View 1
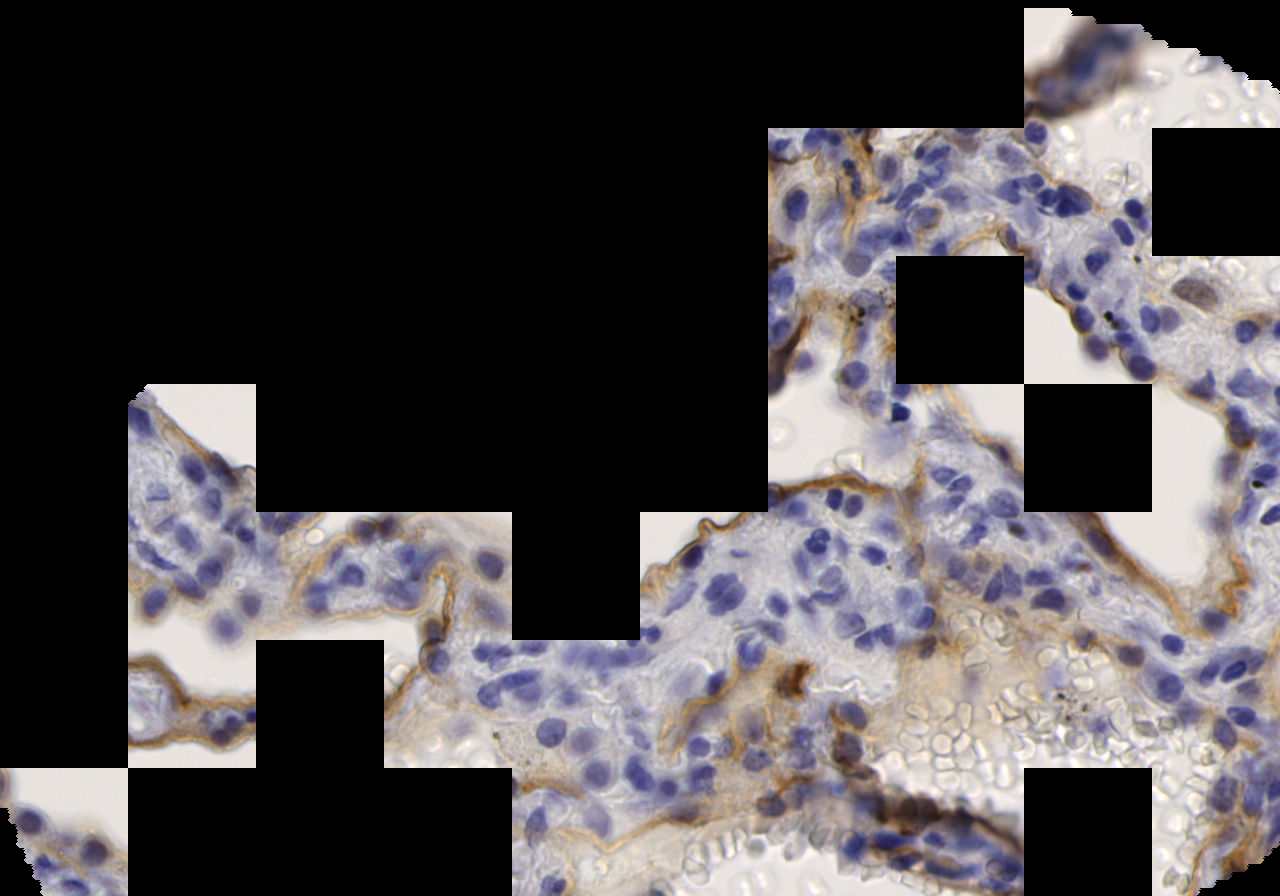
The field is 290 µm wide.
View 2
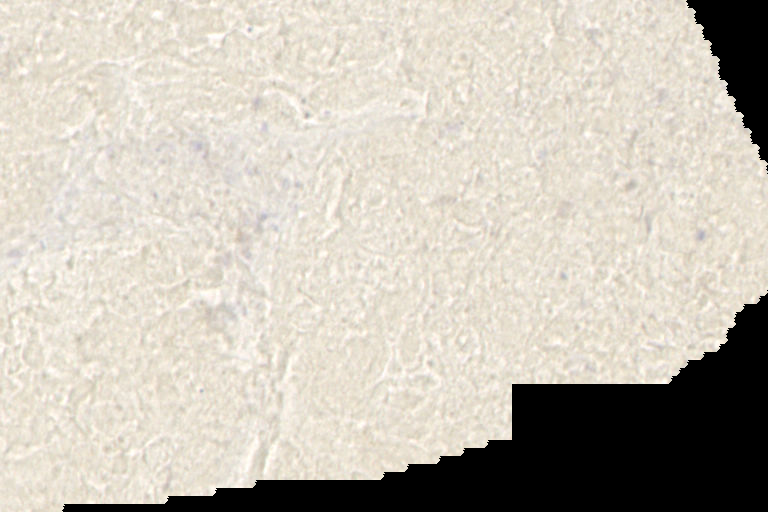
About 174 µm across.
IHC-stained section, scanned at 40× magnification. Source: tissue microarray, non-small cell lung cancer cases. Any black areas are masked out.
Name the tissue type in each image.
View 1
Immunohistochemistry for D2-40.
Alveoli.
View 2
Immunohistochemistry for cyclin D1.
Necrosis.